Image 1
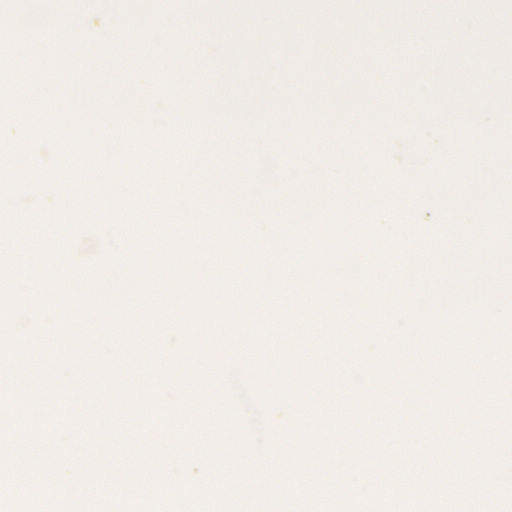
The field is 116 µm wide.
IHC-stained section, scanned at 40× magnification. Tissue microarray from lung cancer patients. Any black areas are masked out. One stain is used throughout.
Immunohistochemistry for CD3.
Labeled "background".
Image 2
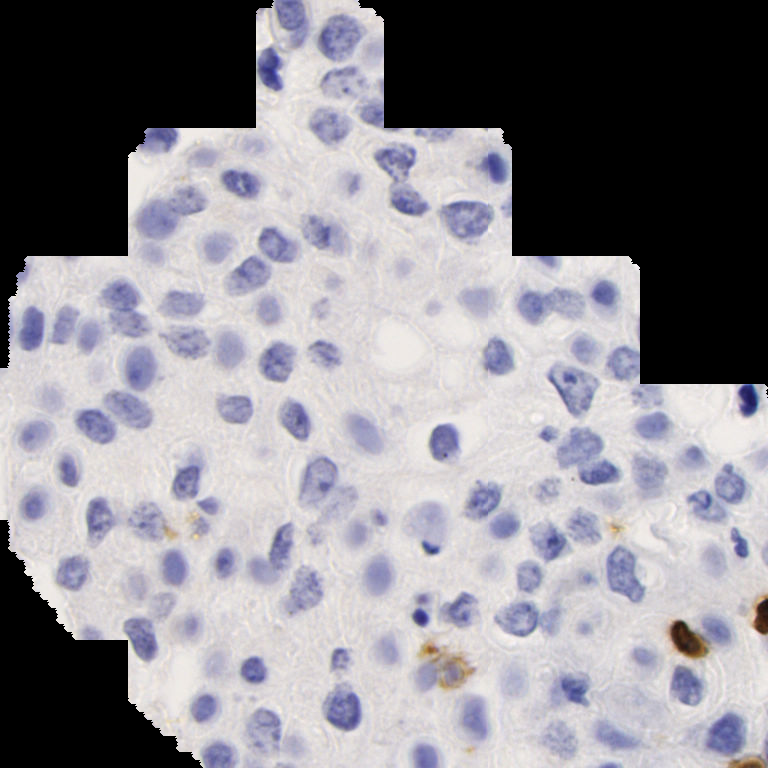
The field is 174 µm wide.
The region was marked as tumor.